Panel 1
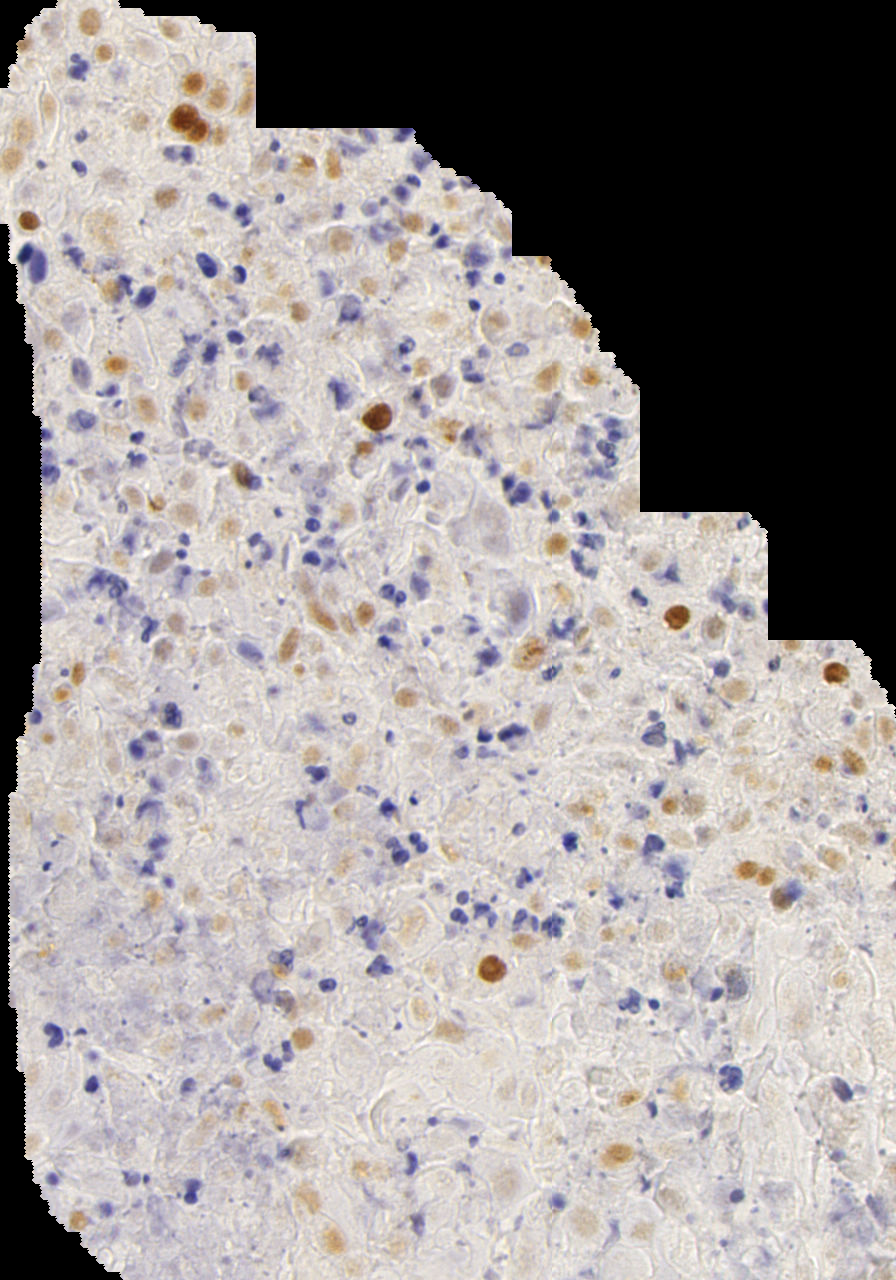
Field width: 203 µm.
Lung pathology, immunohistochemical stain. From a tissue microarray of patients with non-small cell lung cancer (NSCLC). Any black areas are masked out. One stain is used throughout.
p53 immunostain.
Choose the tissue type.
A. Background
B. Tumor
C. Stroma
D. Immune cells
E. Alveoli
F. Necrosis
F. Necrosis
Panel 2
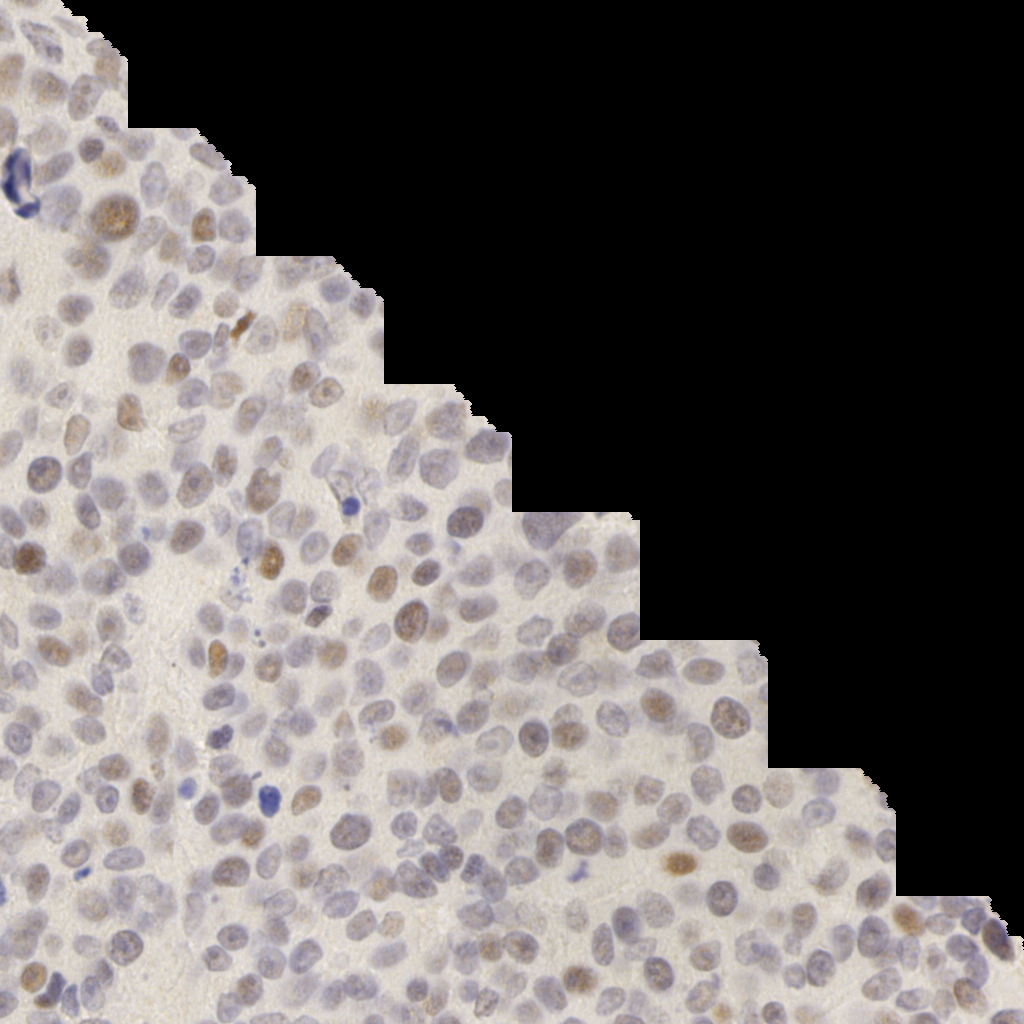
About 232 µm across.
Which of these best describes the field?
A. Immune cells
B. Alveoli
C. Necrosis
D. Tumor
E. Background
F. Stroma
D. Tumor